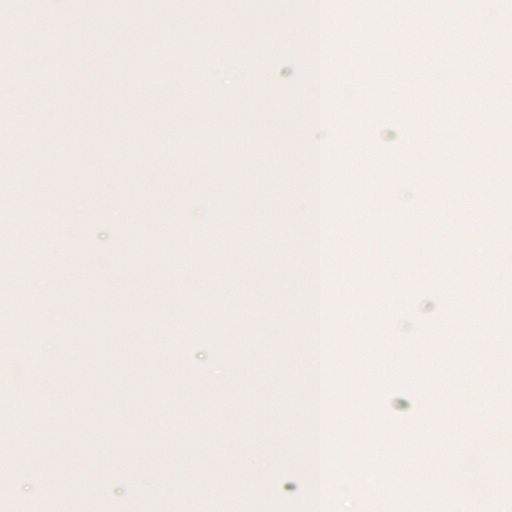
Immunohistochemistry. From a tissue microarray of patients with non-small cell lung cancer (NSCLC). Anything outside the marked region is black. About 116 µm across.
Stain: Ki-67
Tissue: background